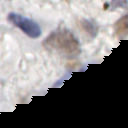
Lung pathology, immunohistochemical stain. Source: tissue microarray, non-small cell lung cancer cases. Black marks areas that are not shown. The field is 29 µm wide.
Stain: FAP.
The field consists mainly of alveolar tissue.